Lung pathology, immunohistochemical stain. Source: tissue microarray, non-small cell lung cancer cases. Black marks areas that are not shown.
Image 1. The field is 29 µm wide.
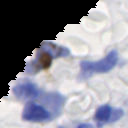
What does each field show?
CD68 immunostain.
Alveoli.
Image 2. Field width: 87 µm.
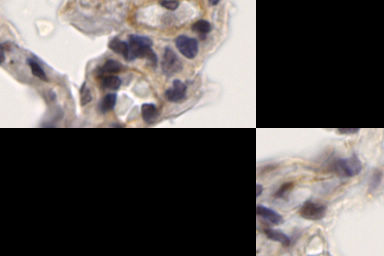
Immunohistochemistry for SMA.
Alveoli.
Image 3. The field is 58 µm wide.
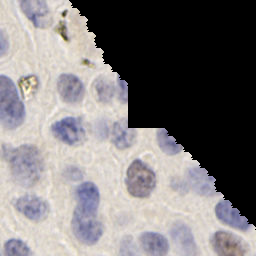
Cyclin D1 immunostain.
Tumor tissue.